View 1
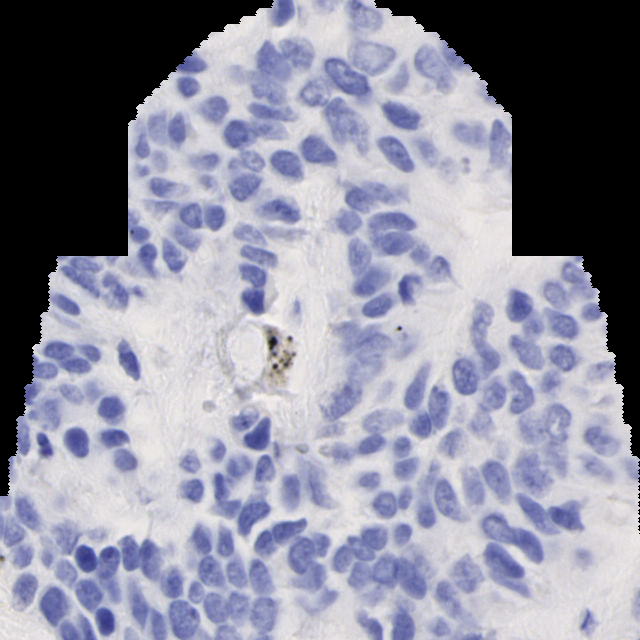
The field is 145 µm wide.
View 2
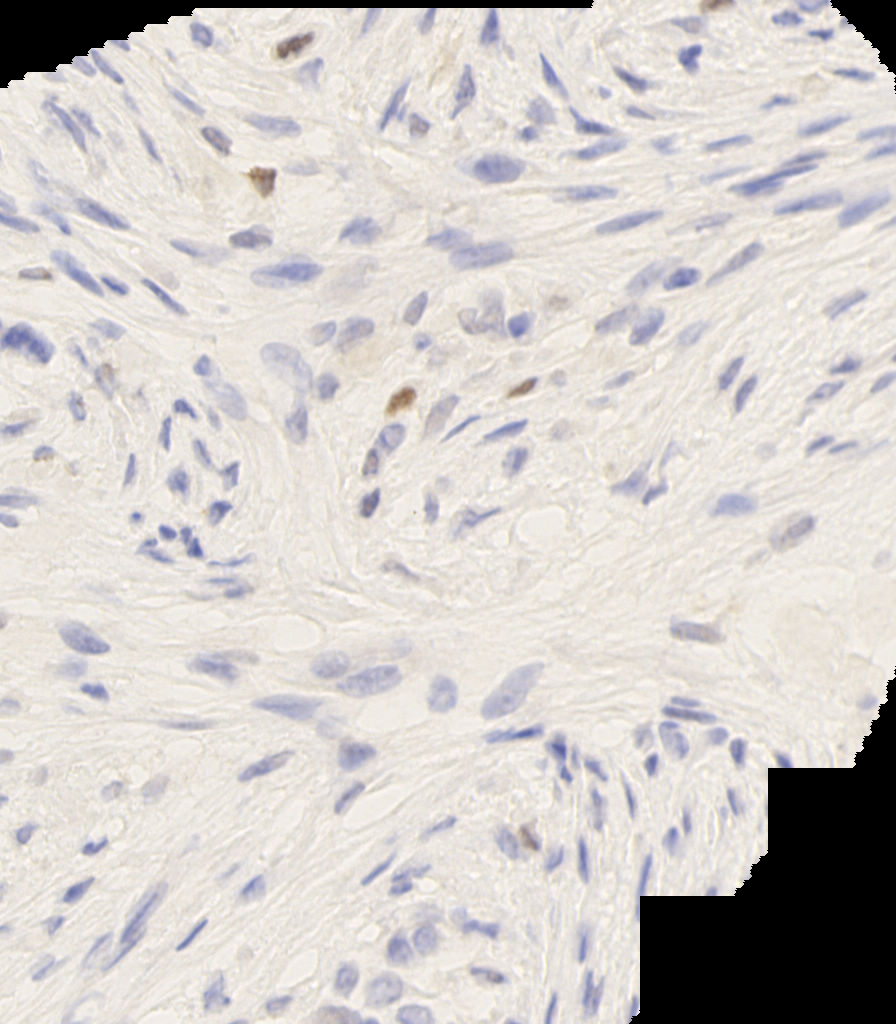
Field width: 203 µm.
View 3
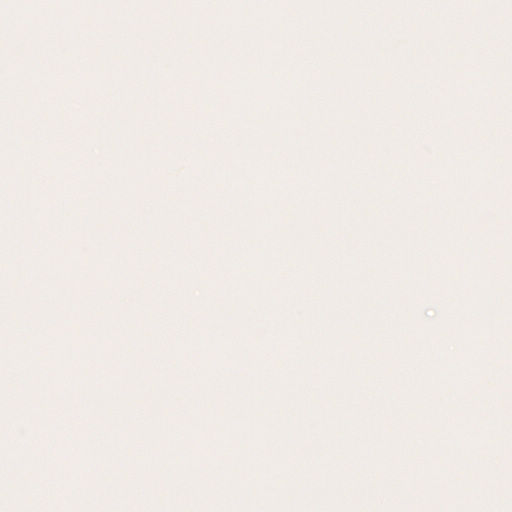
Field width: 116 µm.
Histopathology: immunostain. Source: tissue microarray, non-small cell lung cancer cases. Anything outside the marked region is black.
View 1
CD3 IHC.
Tumor.
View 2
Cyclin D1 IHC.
Stroma.
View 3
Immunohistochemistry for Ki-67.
Labeled "background".